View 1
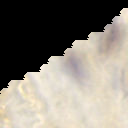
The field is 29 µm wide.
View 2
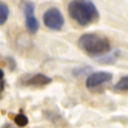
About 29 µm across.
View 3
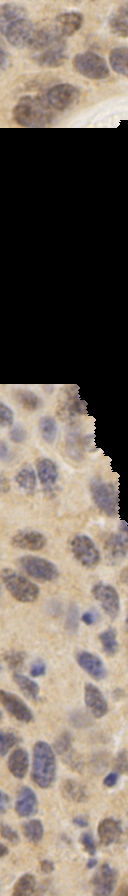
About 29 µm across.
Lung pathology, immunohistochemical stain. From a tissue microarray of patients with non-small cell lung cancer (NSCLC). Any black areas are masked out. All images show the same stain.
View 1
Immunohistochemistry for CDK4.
The region was marked as alveoli.
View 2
Predominantly alveoli.
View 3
The field consists mainly of tumor.